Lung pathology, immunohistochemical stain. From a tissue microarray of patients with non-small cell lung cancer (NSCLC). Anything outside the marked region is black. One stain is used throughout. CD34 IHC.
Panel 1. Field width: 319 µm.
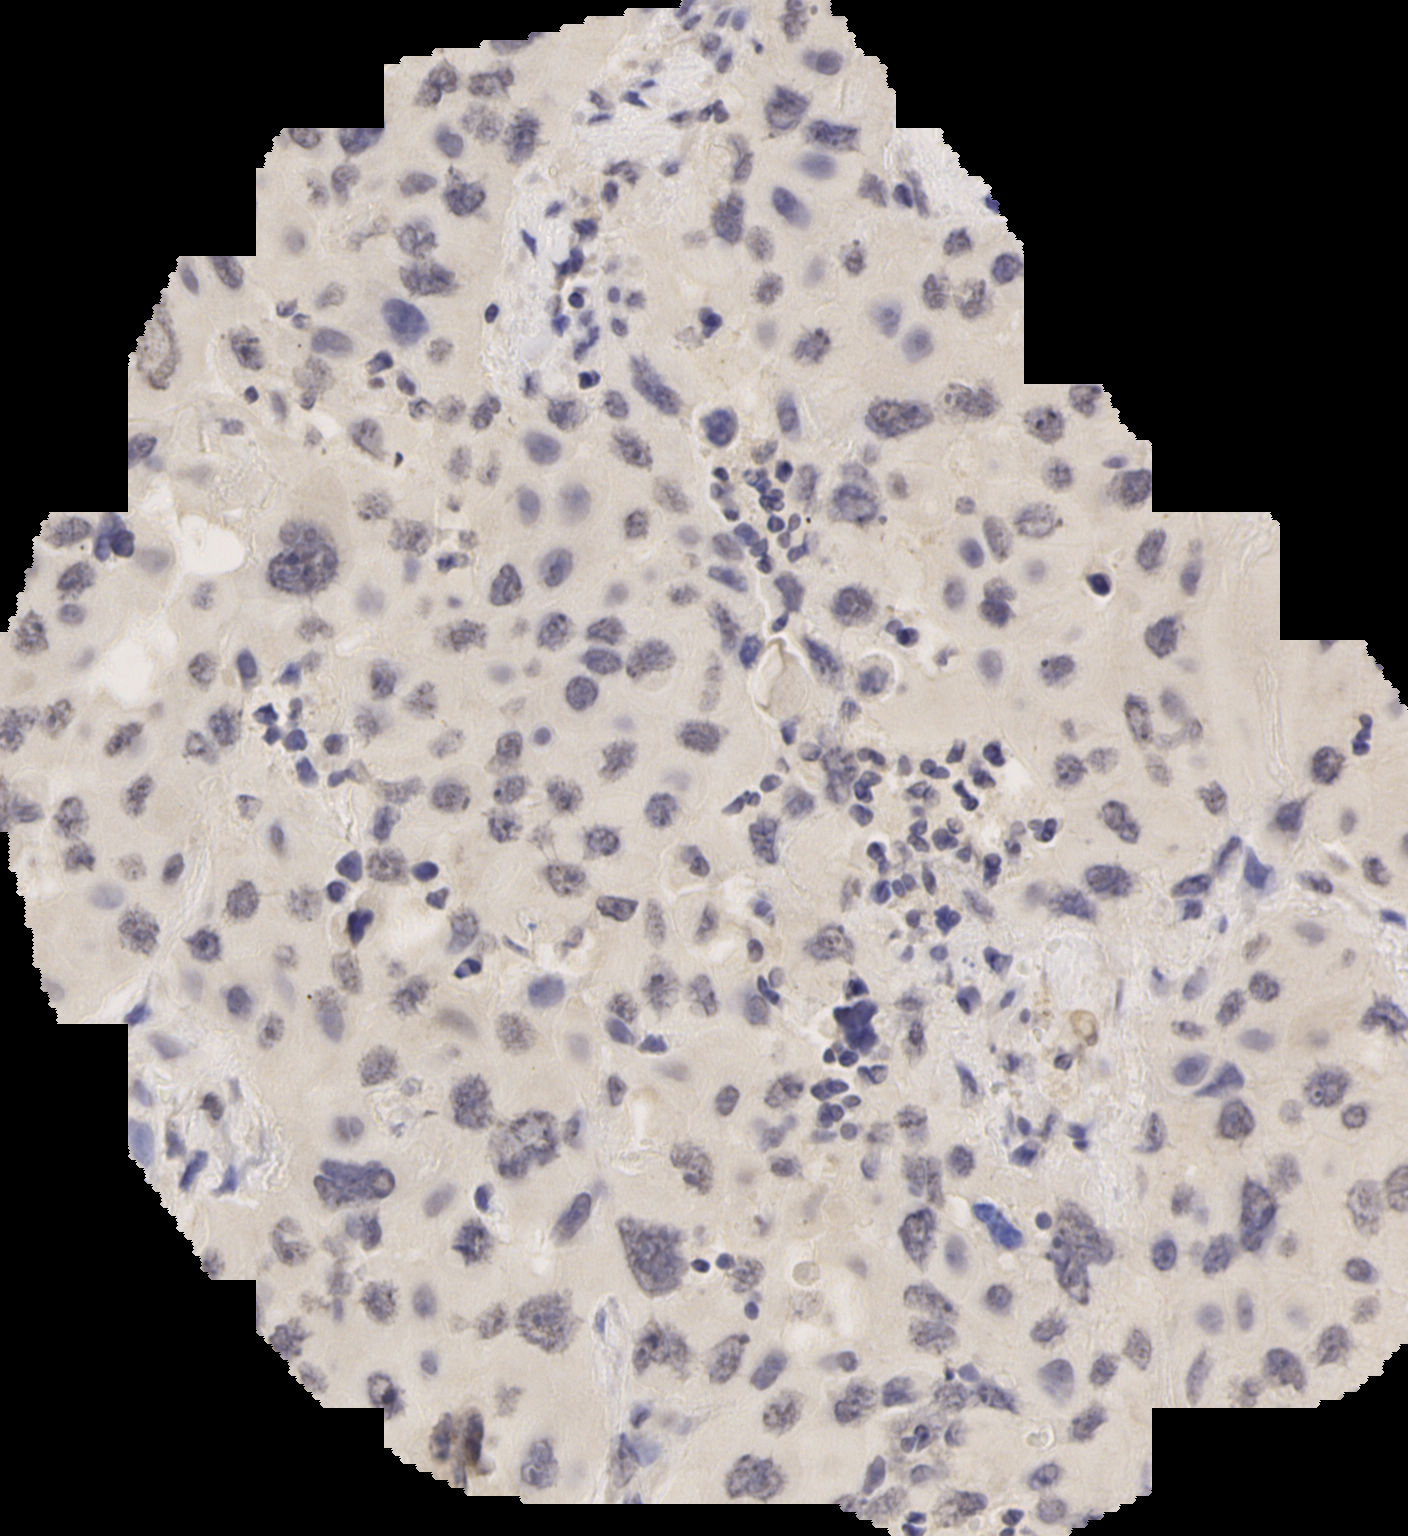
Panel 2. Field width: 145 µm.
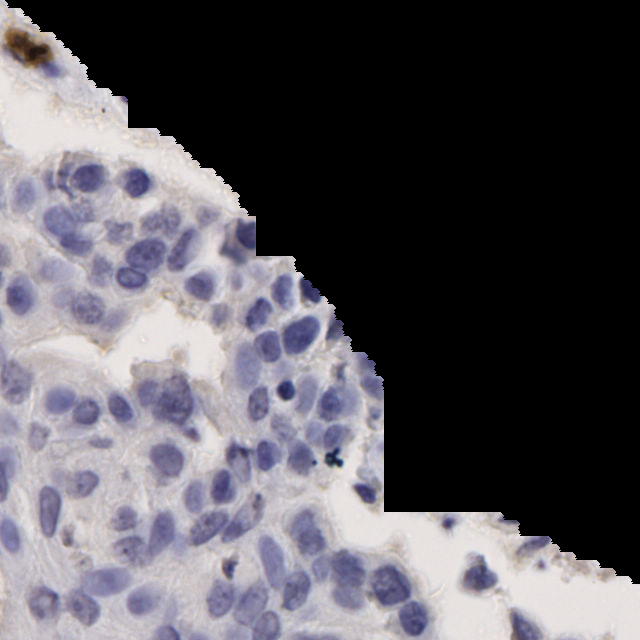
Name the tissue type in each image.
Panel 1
Tumor cells.
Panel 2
Tumor cells.